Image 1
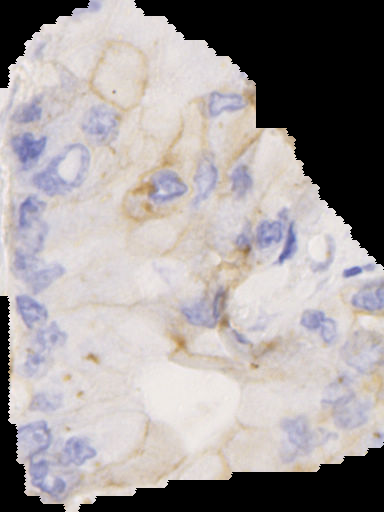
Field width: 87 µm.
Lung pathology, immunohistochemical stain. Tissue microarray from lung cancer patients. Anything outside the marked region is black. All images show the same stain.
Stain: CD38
Tissue: tumor
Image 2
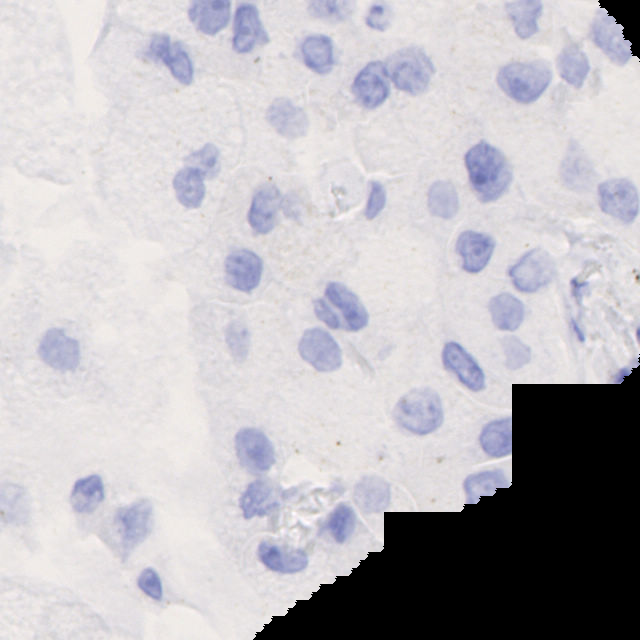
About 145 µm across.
Tissue: tumor
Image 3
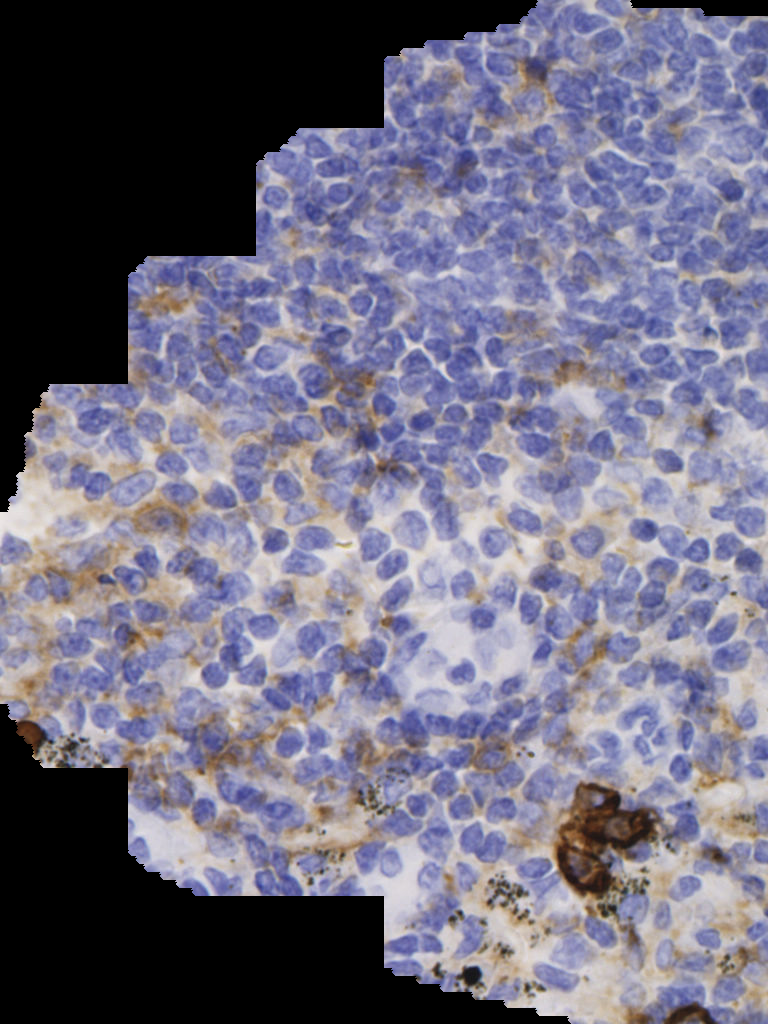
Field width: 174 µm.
Tissue: immune cells